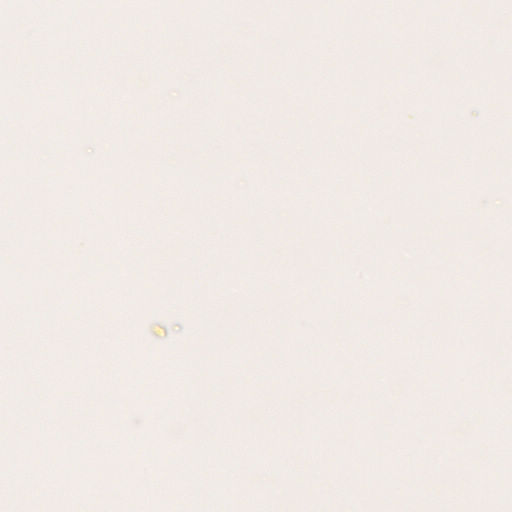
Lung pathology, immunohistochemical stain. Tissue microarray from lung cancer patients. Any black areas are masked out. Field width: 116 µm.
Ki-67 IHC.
{"tissue": "background"}